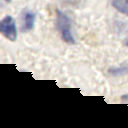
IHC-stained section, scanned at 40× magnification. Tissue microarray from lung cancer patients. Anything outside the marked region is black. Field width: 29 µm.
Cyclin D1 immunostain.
The region was marked as stroma.